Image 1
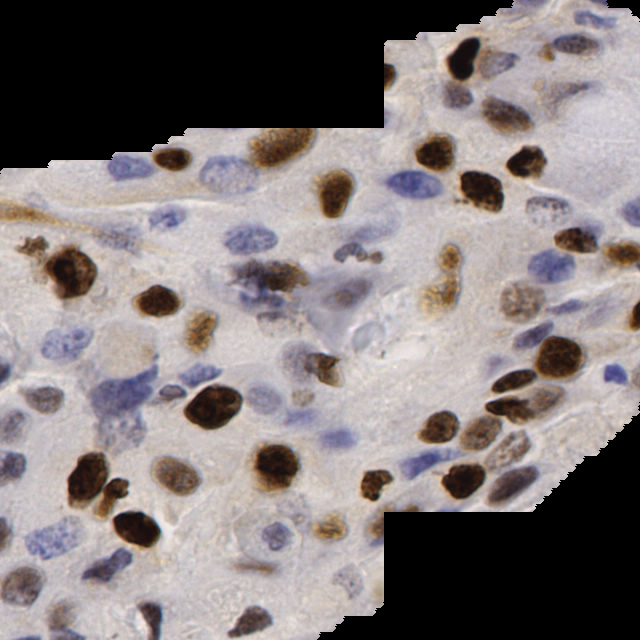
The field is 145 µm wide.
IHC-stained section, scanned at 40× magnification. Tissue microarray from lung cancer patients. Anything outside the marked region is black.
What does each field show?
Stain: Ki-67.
Tumor cells.
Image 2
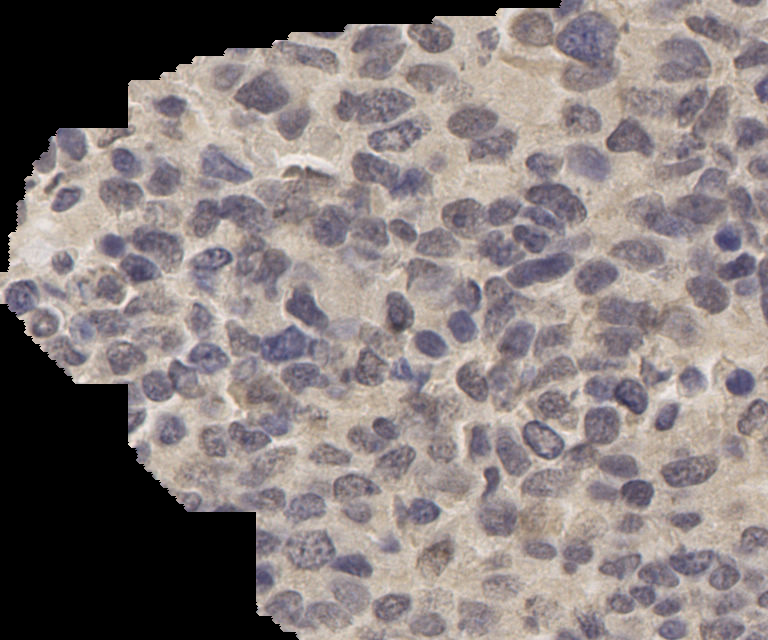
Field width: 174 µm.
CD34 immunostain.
Tumor cells.